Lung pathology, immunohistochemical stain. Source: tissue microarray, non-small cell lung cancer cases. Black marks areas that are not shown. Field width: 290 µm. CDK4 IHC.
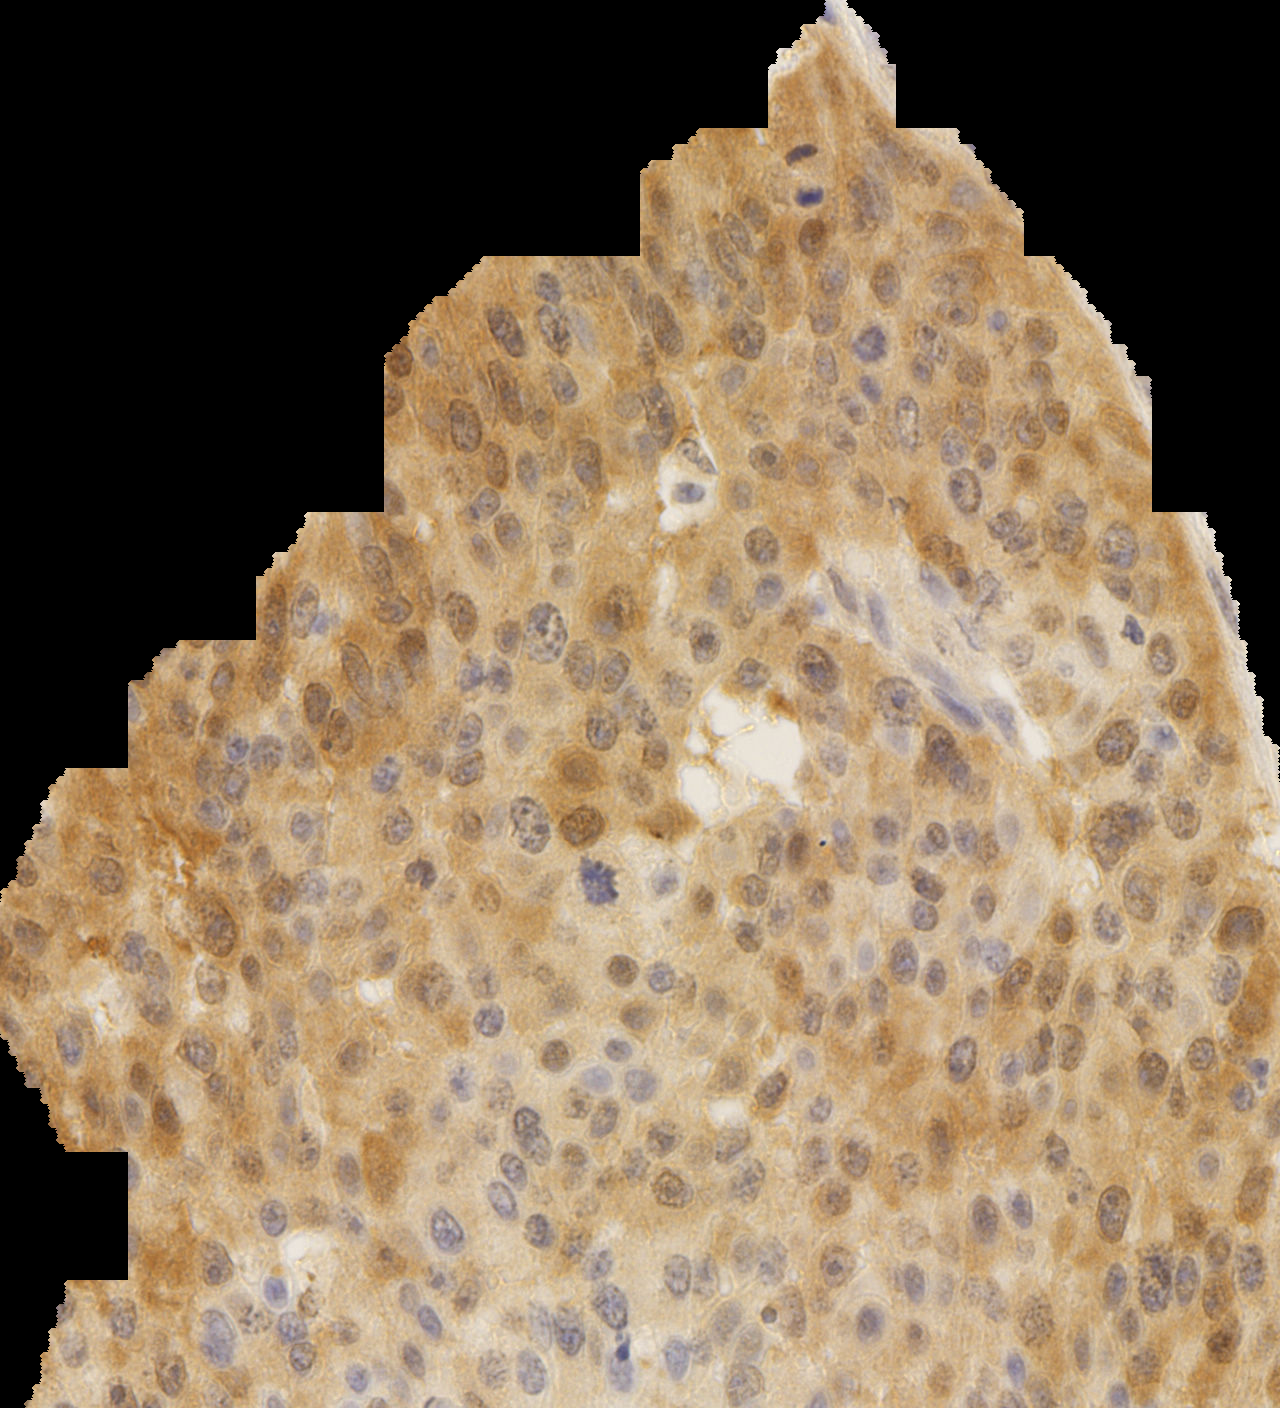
Tissue: tumor